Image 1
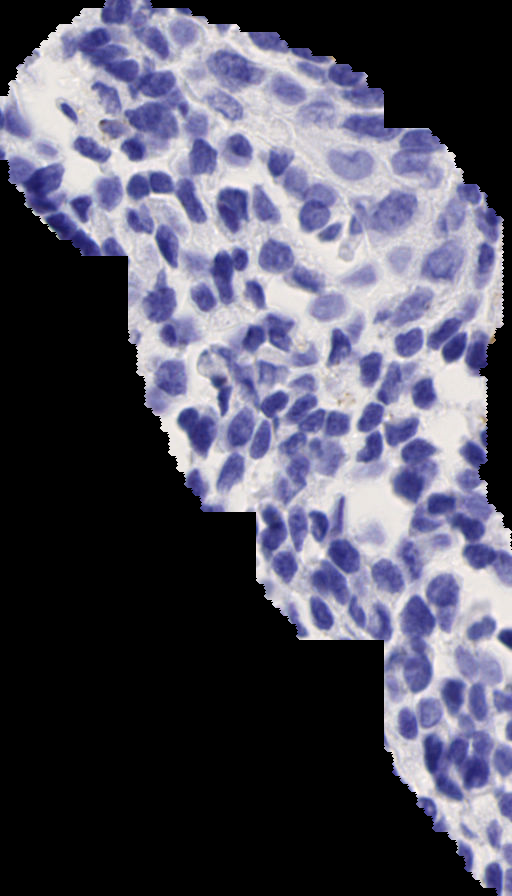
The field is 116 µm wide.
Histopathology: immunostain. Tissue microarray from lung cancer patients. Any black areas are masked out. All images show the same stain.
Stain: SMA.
{"tissue": "tumor"}
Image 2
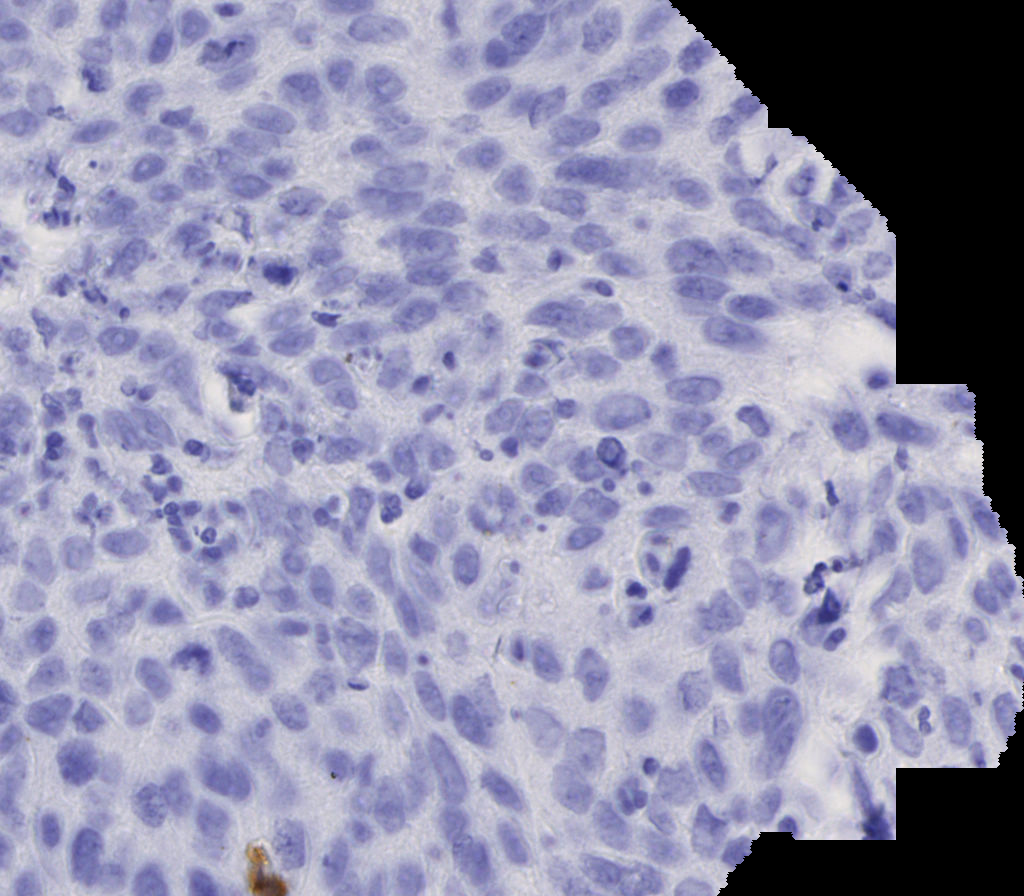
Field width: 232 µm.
{"tissue": "tumor"}